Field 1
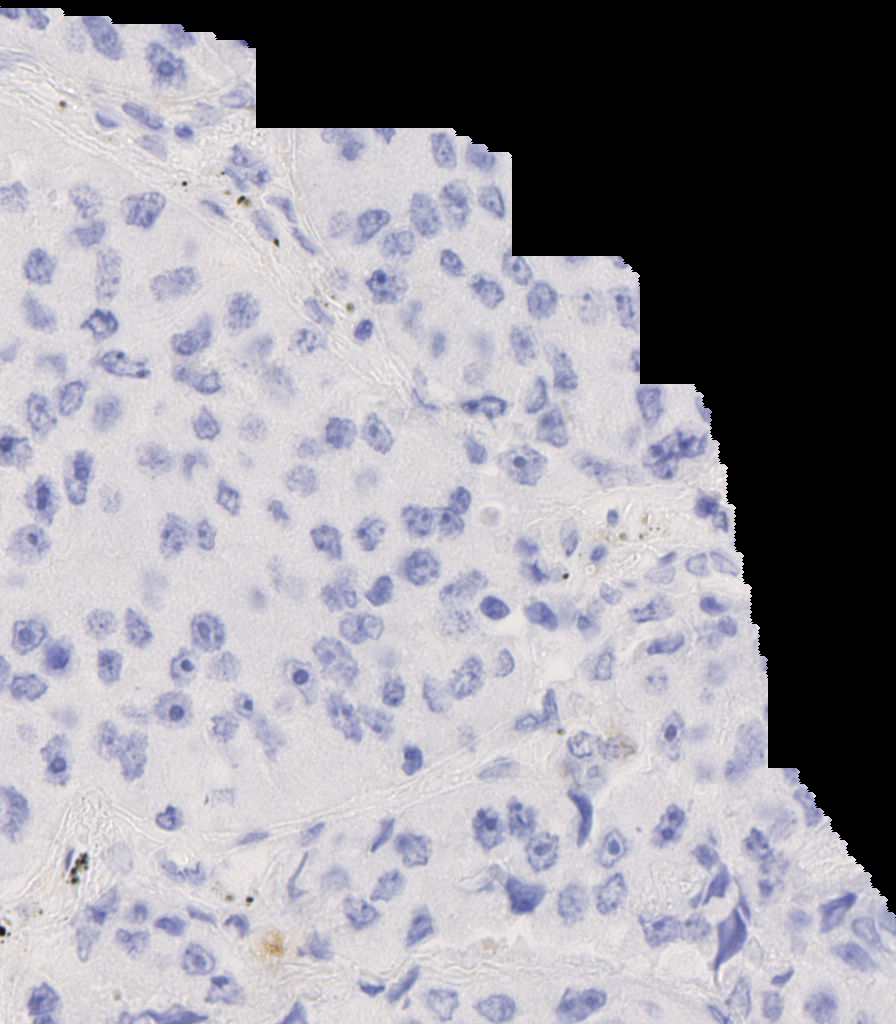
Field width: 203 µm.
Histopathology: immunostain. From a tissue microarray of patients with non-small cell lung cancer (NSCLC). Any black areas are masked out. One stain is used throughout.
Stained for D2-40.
The field consists mainly of tumor tissue.
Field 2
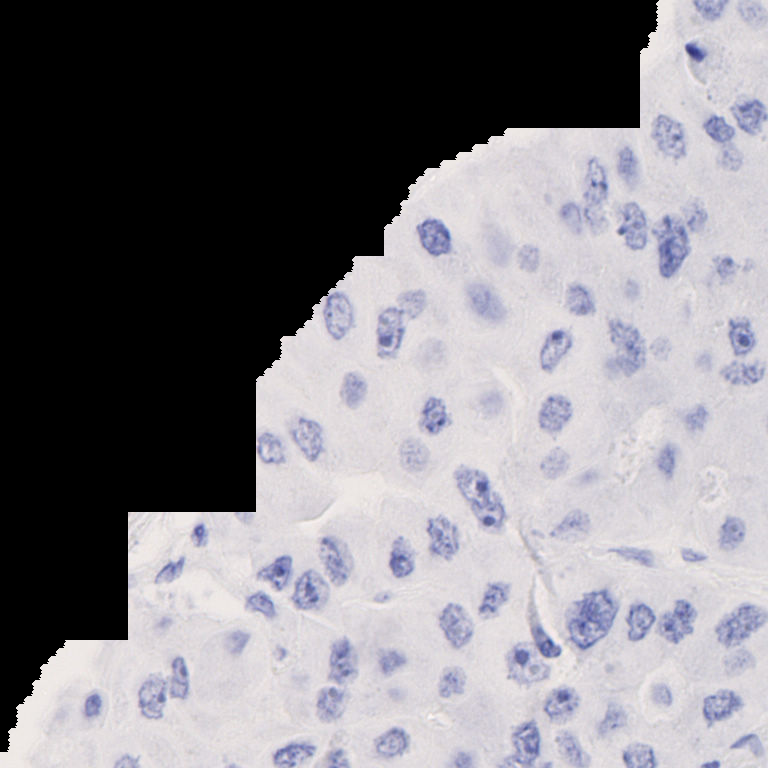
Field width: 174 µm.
The field consists mainly of tumor tissue.